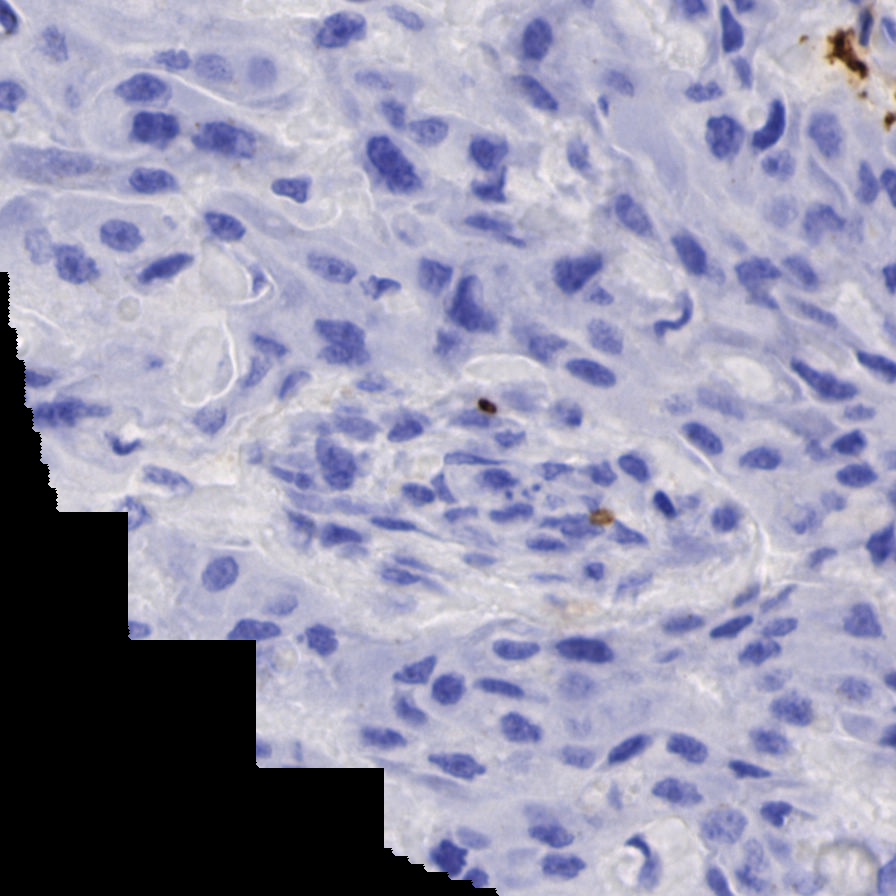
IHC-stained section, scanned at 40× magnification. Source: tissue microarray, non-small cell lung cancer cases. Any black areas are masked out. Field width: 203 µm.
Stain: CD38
Tissue: tumor